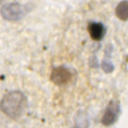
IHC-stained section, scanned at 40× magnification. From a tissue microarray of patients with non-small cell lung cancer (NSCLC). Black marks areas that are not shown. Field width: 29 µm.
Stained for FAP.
The region was marked as alveolar tissue.